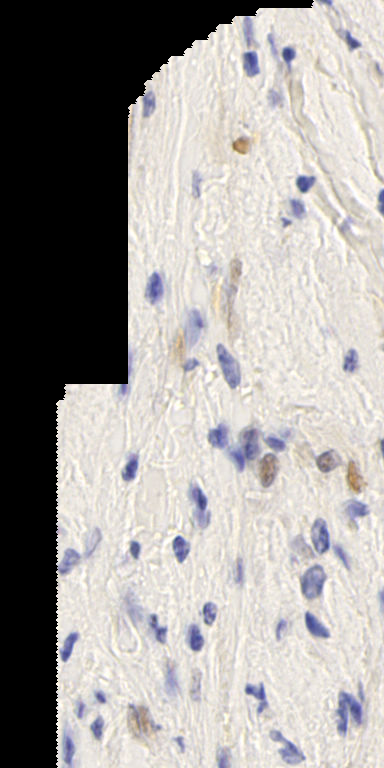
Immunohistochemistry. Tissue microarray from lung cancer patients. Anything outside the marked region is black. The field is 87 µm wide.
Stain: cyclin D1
Tissue: stroma